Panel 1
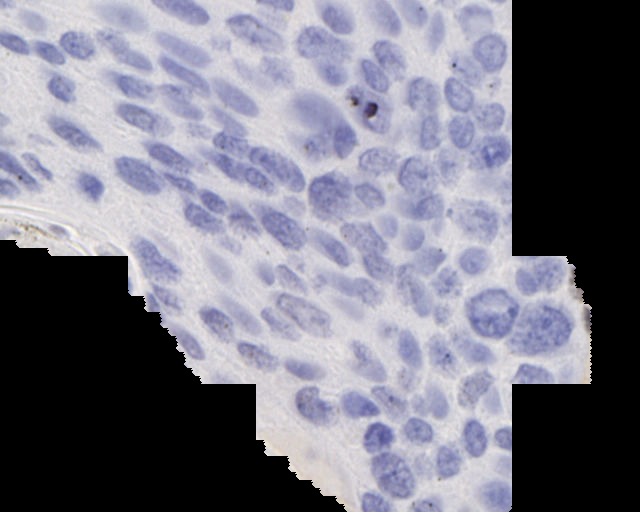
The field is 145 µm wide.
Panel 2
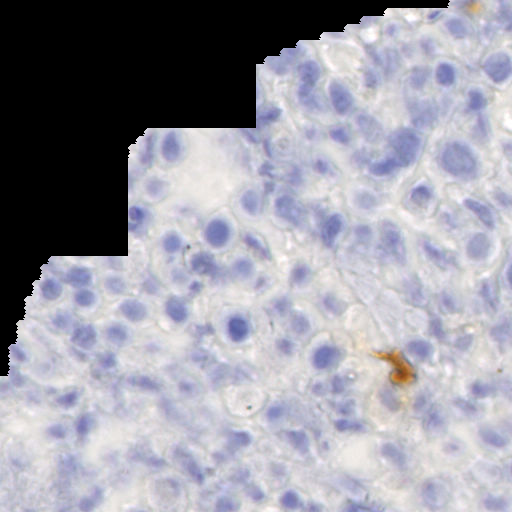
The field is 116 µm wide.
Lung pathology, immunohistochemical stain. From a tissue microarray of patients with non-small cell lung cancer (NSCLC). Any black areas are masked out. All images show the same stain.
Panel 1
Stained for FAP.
Tissue type: tumor cells.
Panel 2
The field consists mainly of tumor cells.